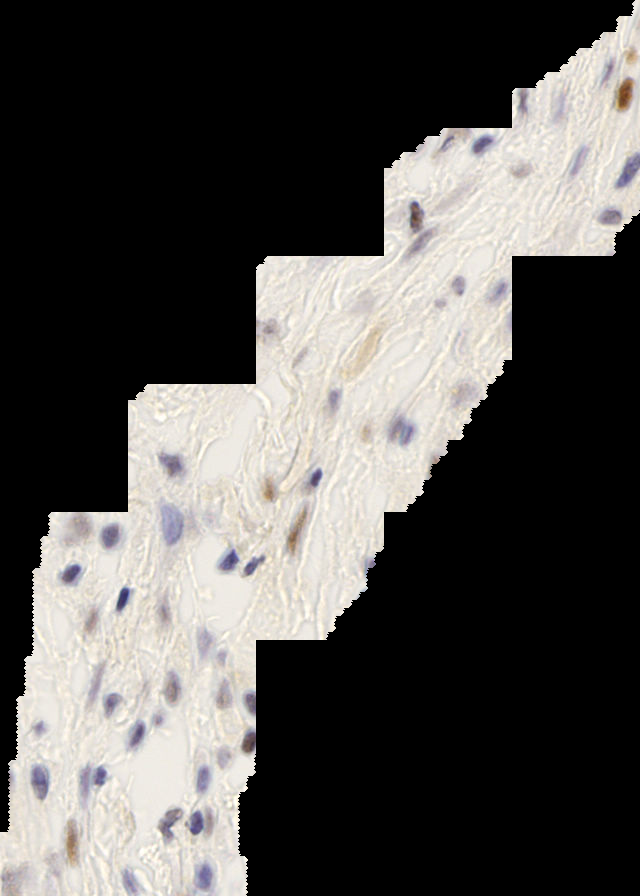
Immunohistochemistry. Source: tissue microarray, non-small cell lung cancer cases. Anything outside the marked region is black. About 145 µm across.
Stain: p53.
Tissue type: stroma.